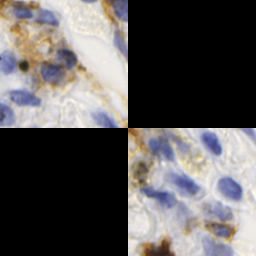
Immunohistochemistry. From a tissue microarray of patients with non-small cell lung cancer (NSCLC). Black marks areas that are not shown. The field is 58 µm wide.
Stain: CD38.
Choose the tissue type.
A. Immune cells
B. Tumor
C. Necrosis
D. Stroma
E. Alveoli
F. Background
E. Alveoli